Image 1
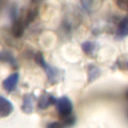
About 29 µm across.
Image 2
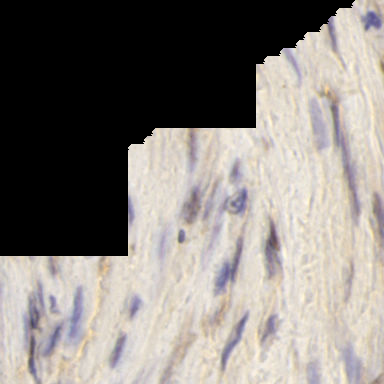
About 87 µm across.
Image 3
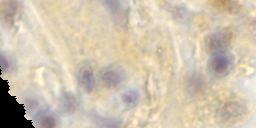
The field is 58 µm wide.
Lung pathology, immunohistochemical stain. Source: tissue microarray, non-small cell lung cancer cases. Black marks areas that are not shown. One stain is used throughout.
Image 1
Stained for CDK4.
The field consists mainly of alveoli.
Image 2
This field shows stromal tissue.
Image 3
The field consists mainly of alveoli.